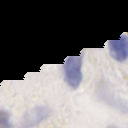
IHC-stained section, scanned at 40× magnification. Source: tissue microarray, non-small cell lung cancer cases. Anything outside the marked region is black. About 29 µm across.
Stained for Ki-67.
The field consists mainly of alveolar tissue.